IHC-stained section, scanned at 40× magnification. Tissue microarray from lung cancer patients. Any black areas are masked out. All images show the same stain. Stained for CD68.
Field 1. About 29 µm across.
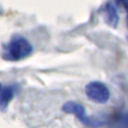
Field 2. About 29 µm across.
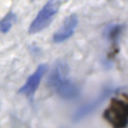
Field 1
The region was marked as alveolar tissue.
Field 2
The field consists mainly of alveolar tissue.